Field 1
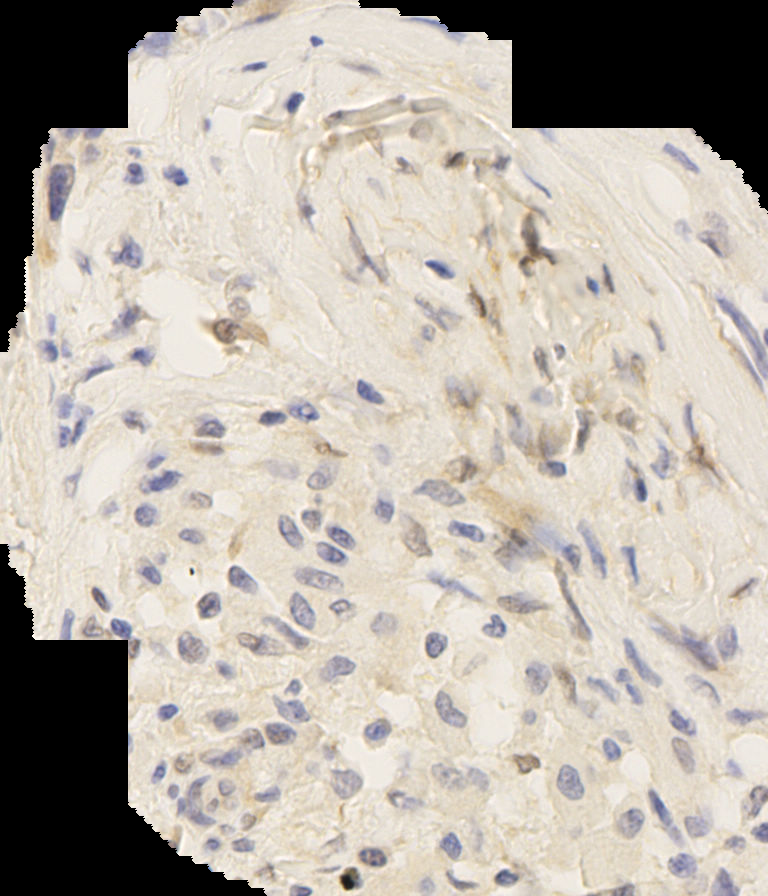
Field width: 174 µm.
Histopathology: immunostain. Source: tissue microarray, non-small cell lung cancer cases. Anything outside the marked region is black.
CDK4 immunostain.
Stroma.
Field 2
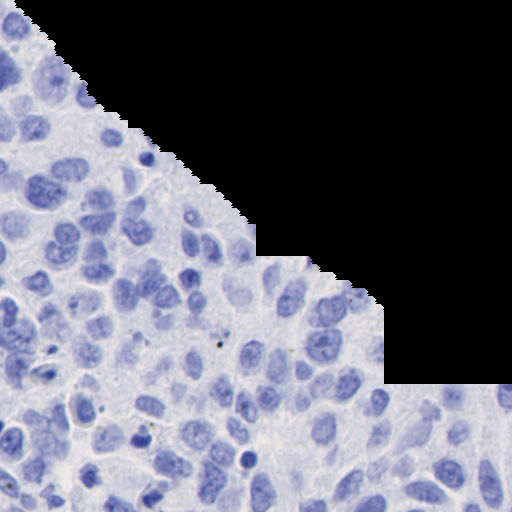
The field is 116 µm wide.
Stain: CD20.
Tissue type: tumor tissue.